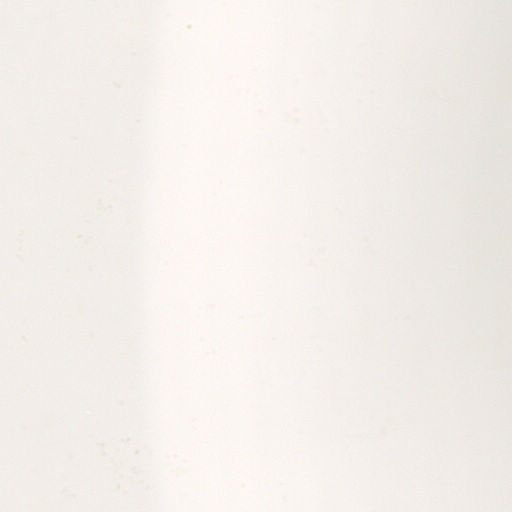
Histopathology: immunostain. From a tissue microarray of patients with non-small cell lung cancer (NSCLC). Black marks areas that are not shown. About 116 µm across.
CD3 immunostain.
Tissue type: background.